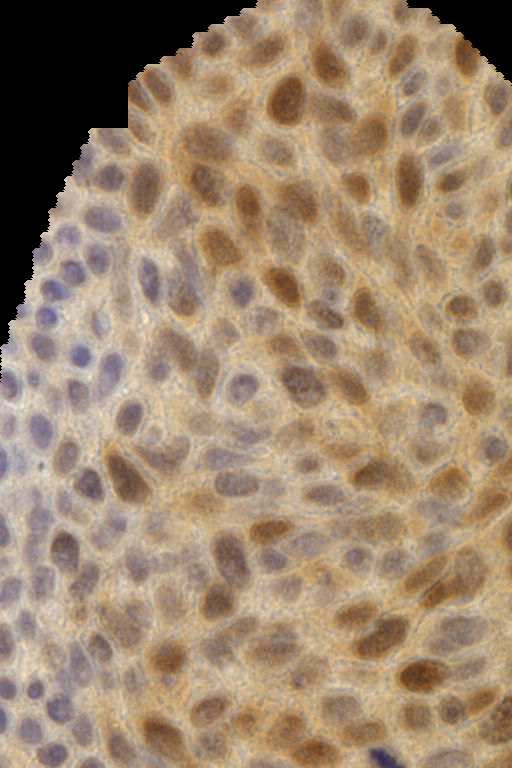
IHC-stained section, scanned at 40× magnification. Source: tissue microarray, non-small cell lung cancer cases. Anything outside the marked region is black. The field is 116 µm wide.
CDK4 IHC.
The region was marked as tumor cells.